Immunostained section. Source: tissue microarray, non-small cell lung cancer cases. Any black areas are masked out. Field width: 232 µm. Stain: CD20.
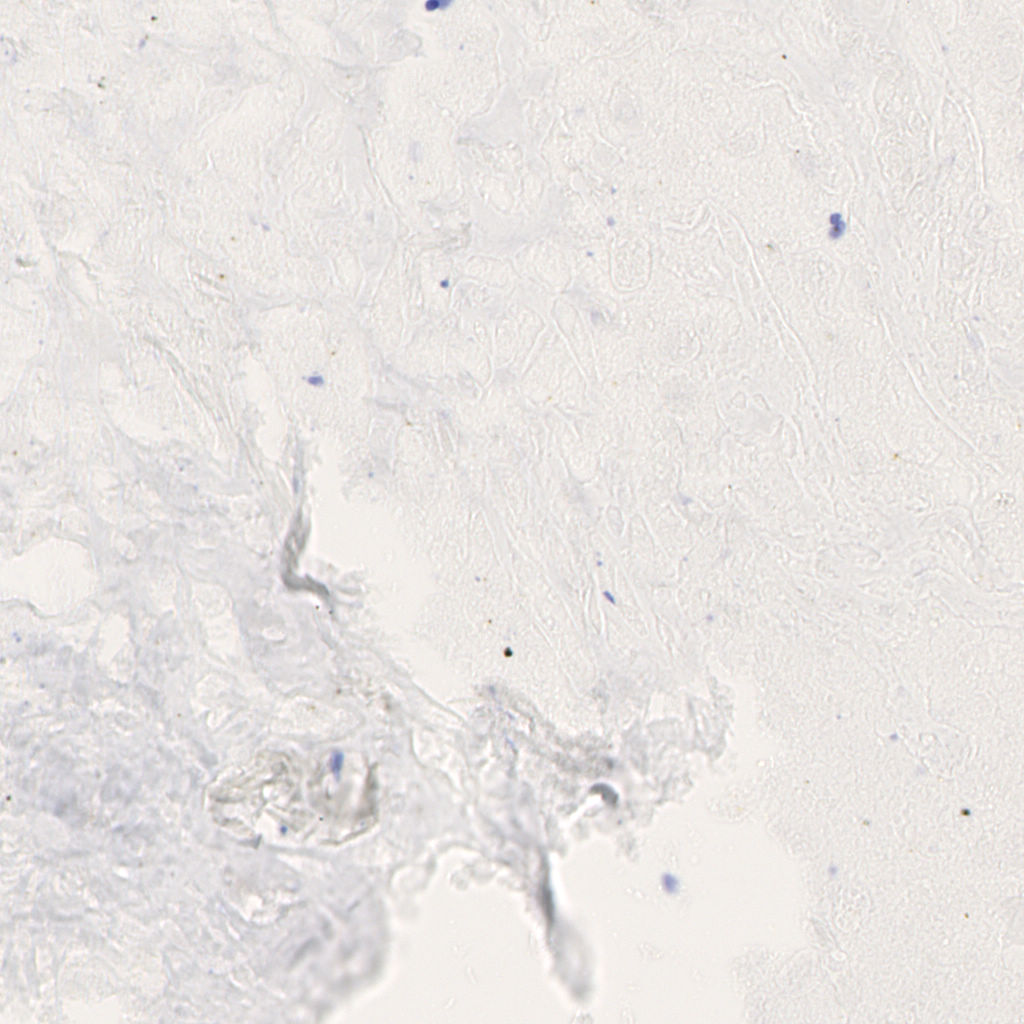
The field consists mainly of necrotic tissue.